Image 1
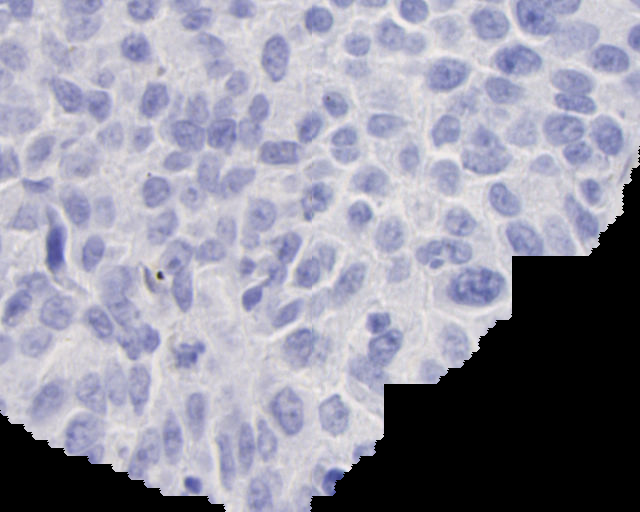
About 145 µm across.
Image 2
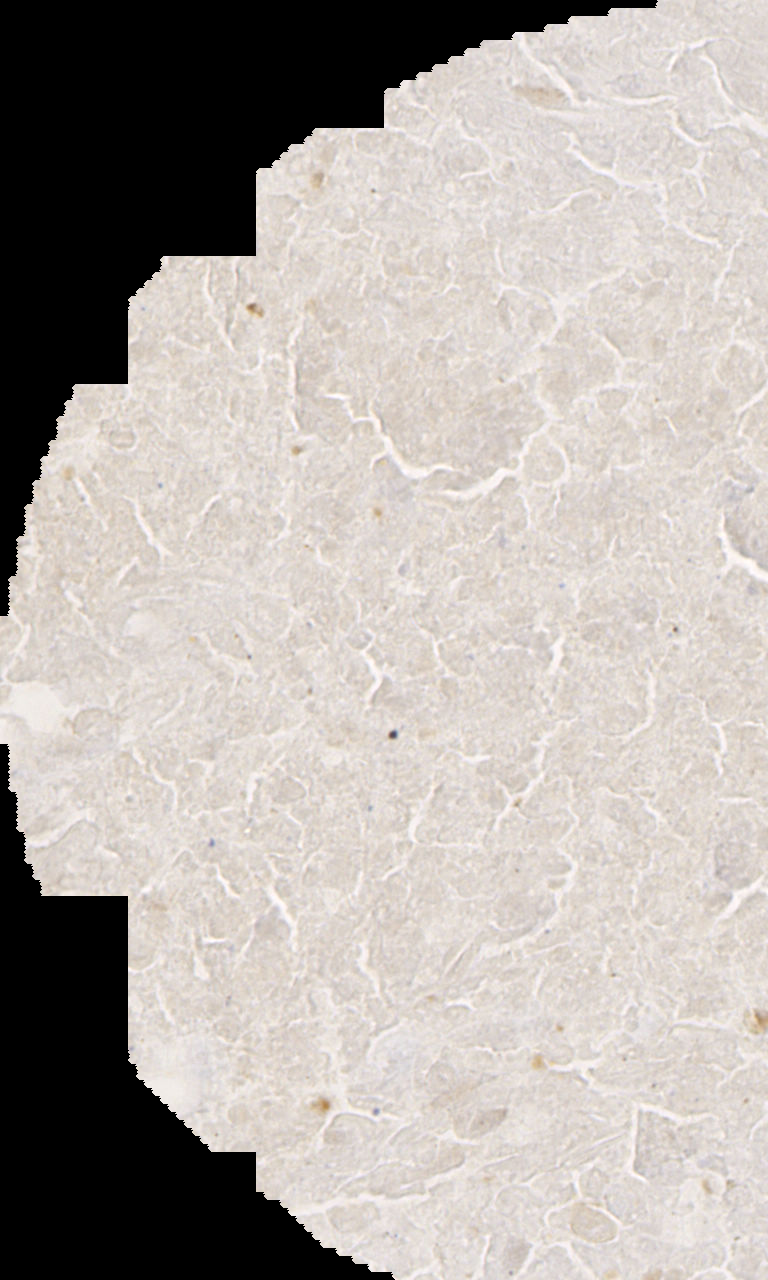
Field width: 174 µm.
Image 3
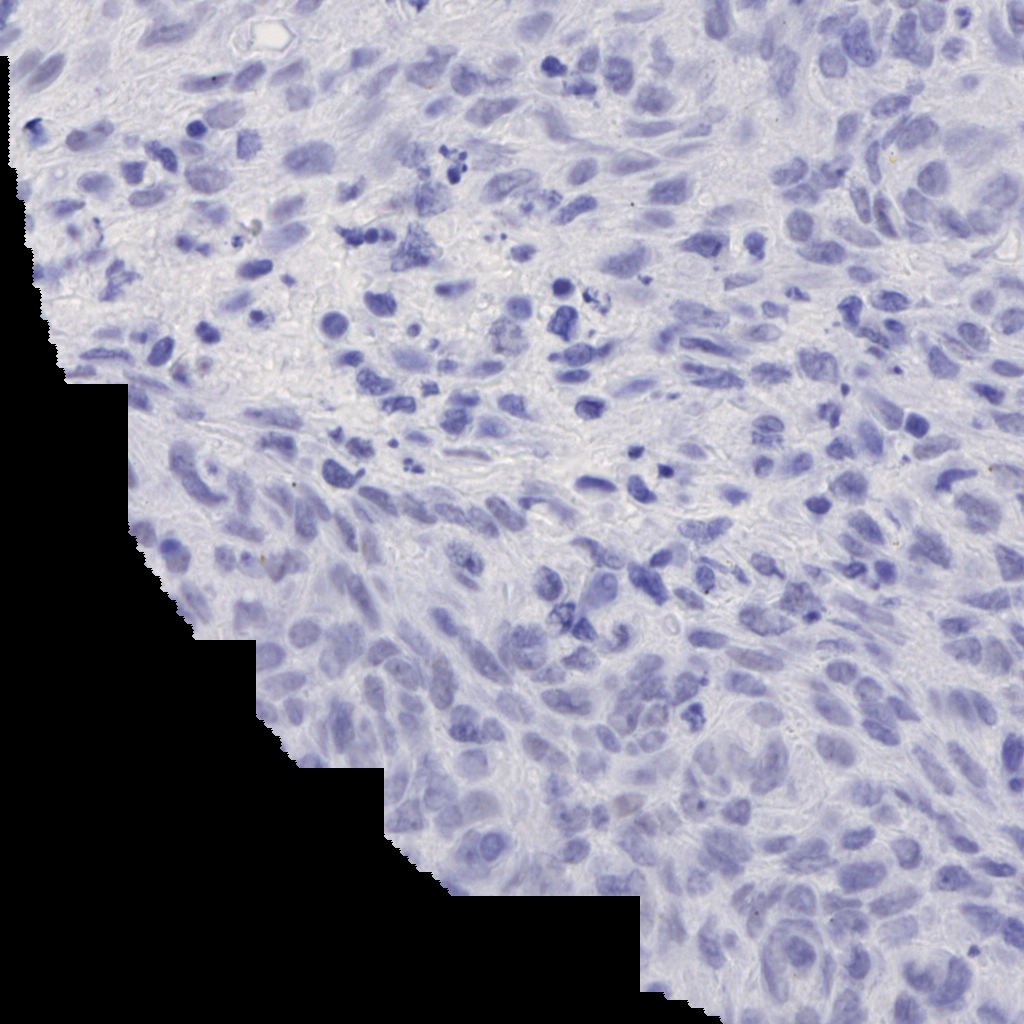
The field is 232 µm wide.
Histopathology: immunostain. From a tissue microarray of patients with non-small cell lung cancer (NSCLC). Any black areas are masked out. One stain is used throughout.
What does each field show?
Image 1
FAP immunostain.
Tumor tissue.
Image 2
Necrosis.
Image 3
Tumor tissue.